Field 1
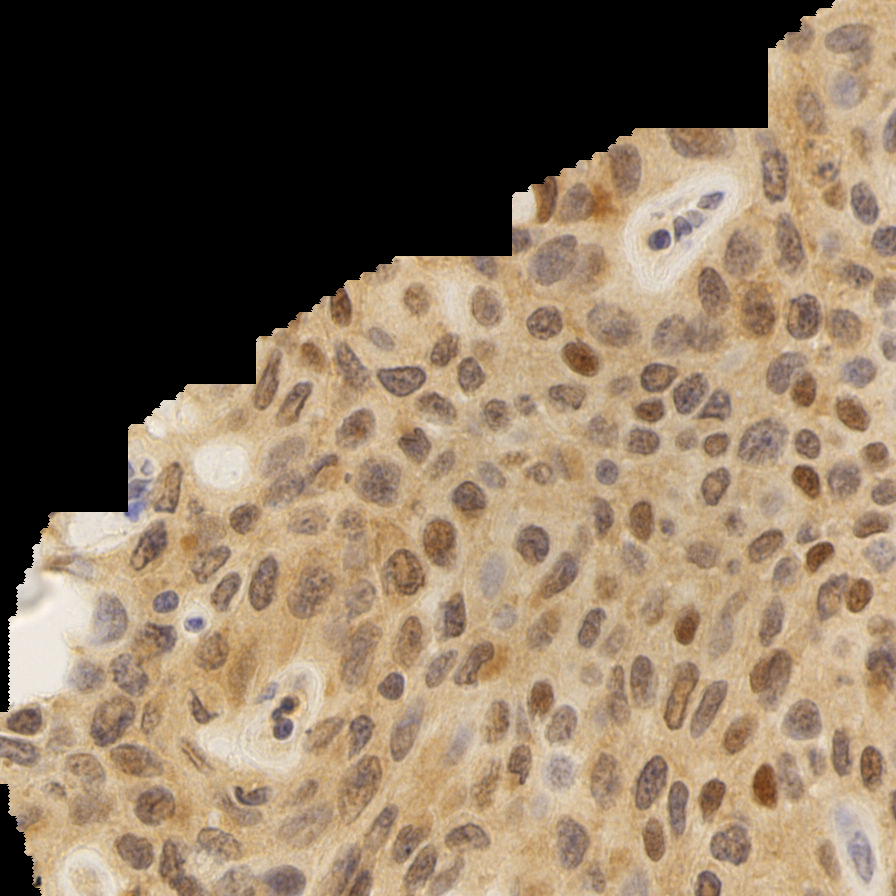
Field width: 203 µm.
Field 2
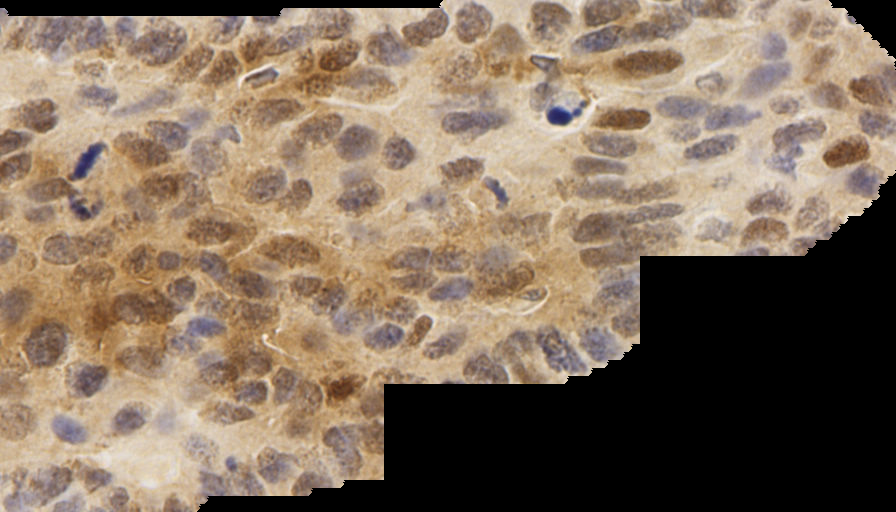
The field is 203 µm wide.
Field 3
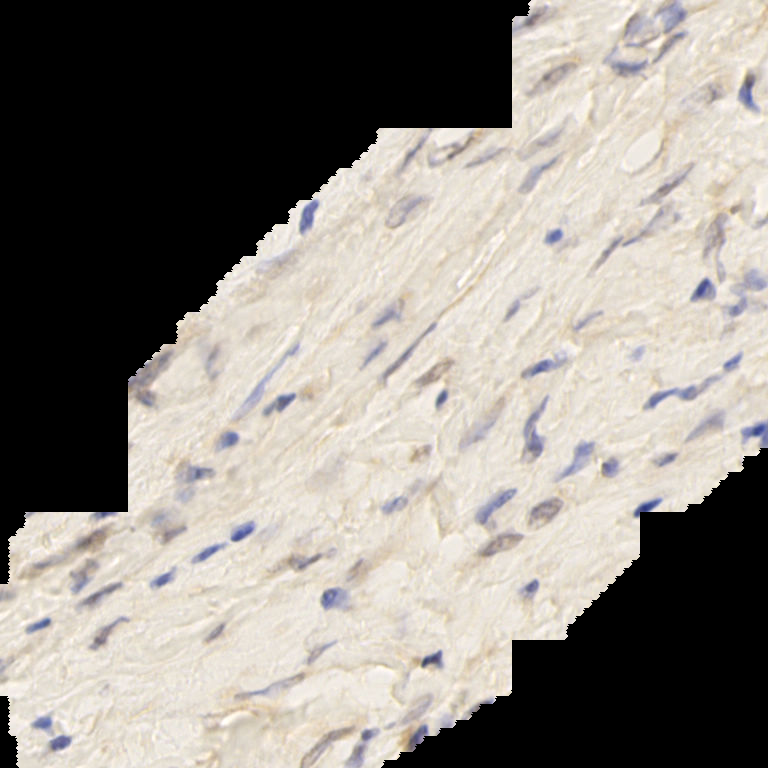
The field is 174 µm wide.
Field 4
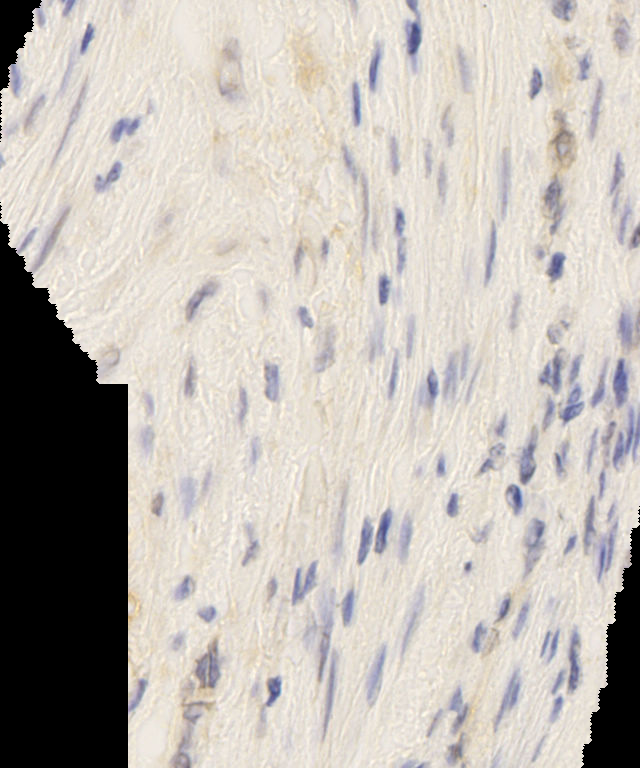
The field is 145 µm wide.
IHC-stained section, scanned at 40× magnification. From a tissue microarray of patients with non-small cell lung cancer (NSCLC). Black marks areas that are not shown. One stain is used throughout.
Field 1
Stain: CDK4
Tissue: tumor
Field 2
Tissue: tumor
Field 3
Tissue: stroma
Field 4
Tissue: stroma